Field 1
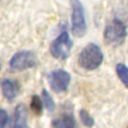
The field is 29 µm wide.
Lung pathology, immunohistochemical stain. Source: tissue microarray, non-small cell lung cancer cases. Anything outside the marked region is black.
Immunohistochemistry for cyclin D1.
The field consists mainly of alveolar tissue.
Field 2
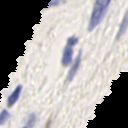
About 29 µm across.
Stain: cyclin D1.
Tissue type: stroma.
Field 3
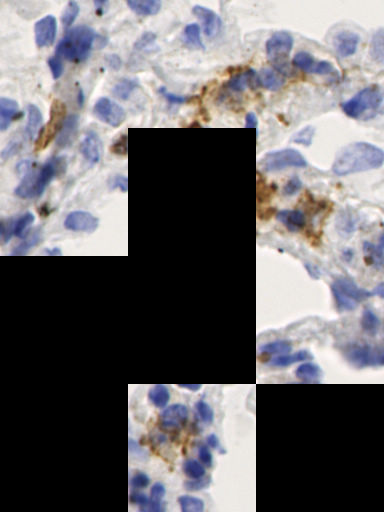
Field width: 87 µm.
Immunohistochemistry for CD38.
This field shows alveolar tissue.
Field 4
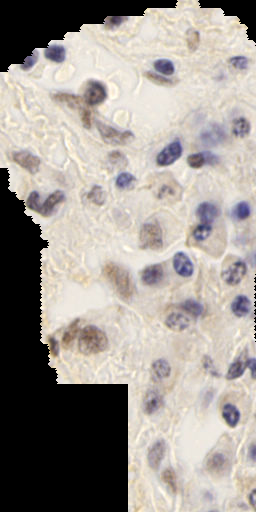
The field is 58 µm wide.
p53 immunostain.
Stroma.